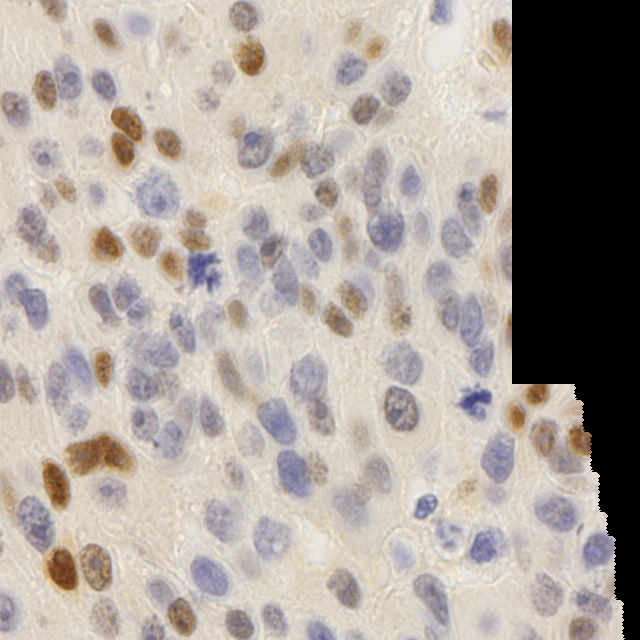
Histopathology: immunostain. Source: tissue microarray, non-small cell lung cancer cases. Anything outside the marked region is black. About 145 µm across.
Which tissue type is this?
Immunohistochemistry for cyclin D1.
Tumor tissue.